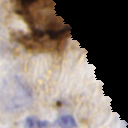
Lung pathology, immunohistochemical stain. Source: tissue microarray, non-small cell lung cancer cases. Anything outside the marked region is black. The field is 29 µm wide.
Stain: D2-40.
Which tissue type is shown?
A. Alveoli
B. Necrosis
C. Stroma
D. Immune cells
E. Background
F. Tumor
A. Alveoli